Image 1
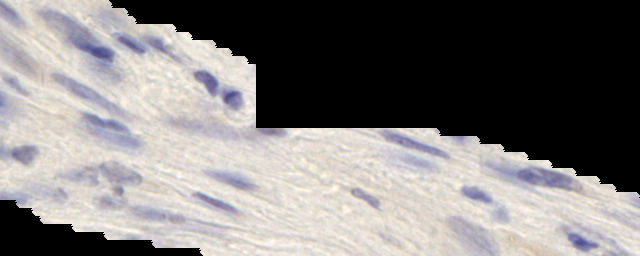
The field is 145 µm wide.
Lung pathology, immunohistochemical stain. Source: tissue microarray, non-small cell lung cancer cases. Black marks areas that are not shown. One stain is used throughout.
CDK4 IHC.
This field shows stromal tissue.
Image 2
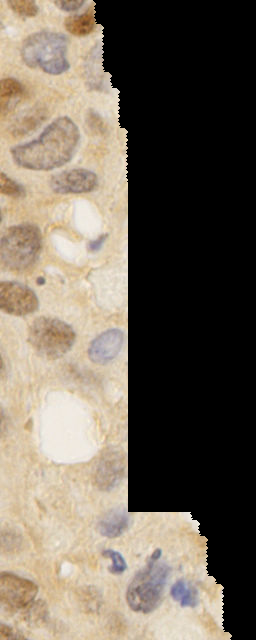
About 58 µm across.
Predominantly tumor tissue.
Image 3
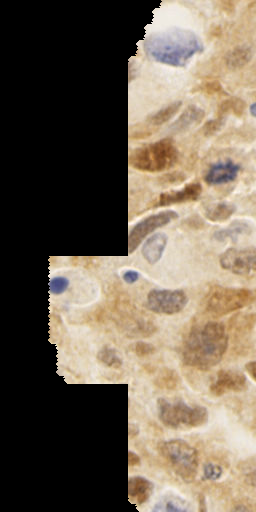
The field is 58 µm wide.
This field shows tumor tissue.
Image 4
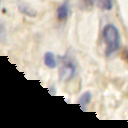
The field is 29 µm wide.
Tissue type: alveoli.
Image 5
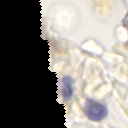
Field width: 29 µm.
The region was marked as alveoli.
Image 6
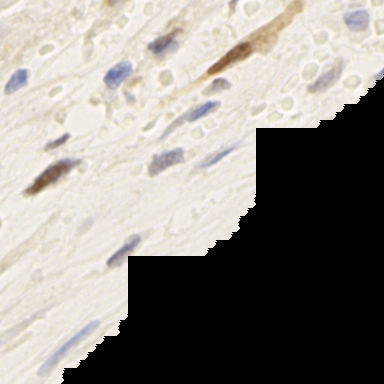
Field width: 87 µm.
Predominantly stromal tissue.